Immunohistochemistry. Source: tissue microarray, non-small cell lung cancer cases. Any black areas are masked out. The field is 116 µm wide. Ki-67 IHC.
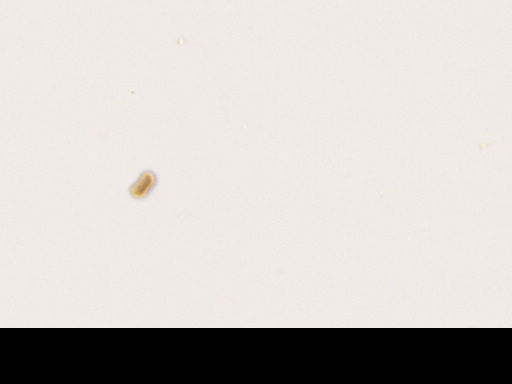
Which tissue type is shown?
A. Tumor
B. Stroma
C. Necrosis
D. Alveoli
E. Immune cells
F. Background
F. Background